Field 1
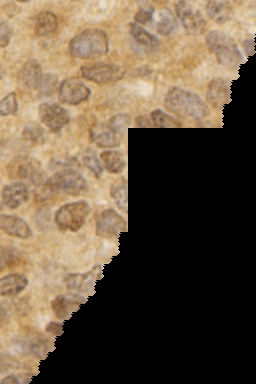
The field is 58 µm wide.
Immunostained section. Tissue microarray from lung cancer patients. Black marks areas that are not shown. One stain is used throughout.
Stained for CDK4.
{"tissue": "tumor"}
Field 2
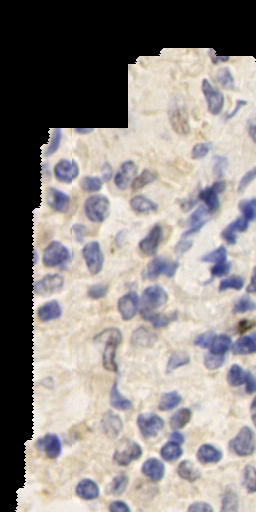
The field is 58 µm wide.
{"tissue": "stroma"}
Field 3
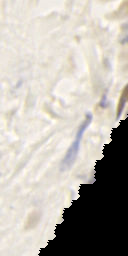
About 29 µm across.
{"tissue": "stroma"}